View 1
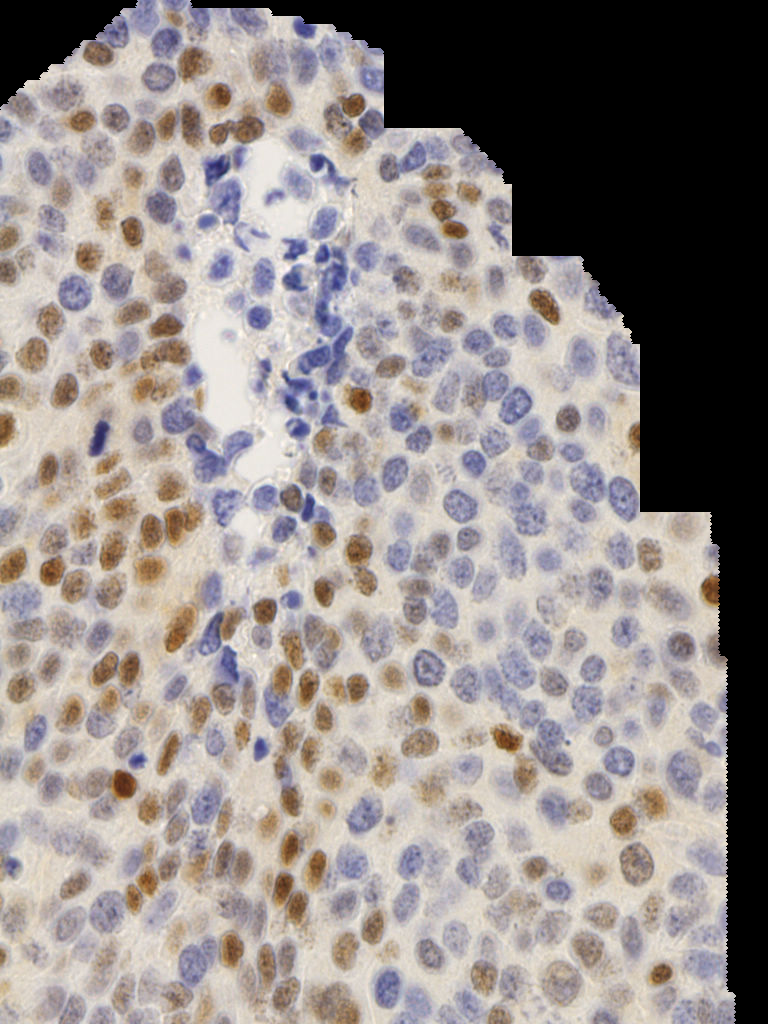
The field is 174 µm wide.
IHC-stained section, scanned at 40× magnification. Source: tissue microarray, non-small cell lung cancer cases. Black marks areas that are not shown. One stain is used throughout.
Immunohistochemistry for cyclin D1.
This field shows tumor.
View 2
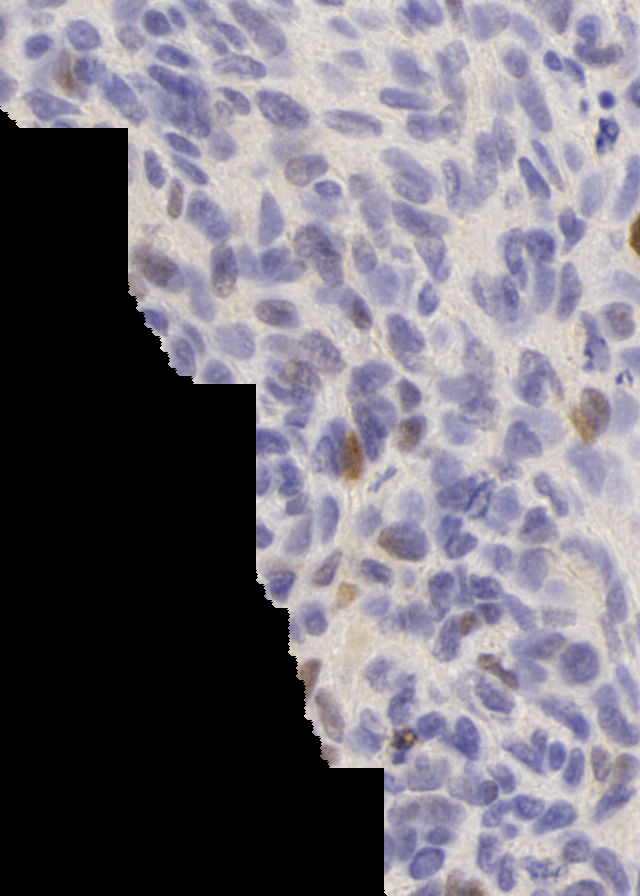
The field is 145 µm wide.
The field consists mainly of tumor.
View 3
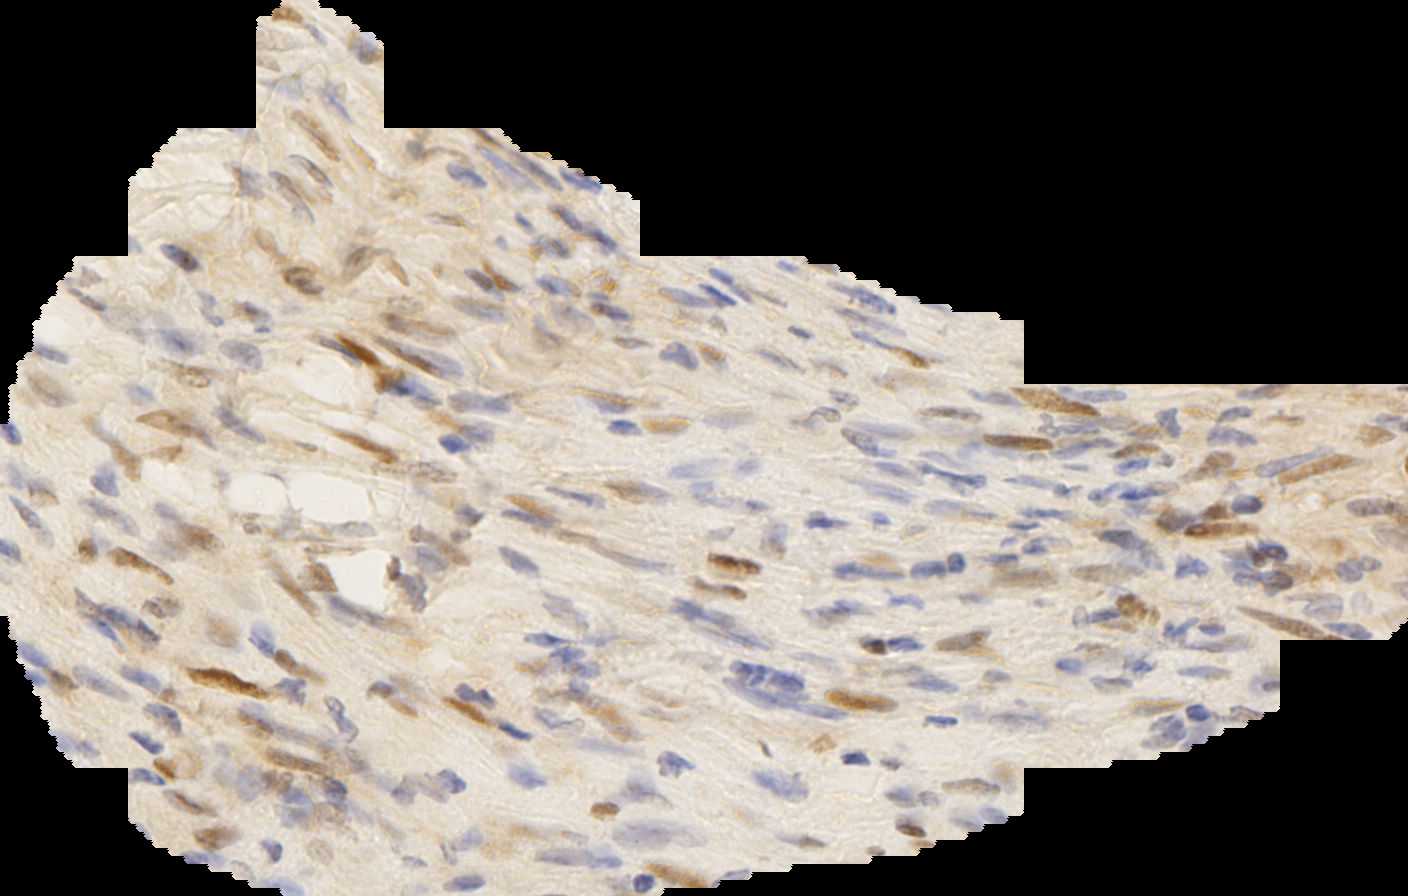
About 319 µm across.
The region was marked as stroma.